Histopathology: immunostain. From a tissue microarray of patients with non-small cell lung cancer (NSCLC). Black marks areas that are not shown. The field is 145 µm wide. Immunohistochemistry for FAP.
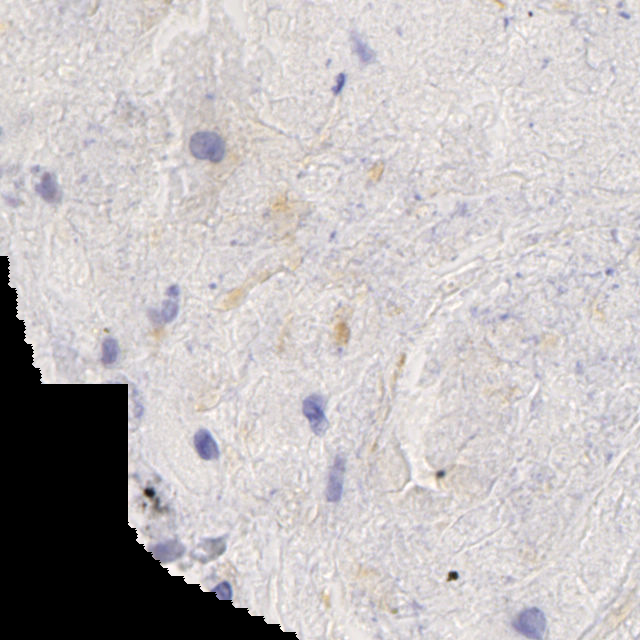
Predominantly necrotic tissue.